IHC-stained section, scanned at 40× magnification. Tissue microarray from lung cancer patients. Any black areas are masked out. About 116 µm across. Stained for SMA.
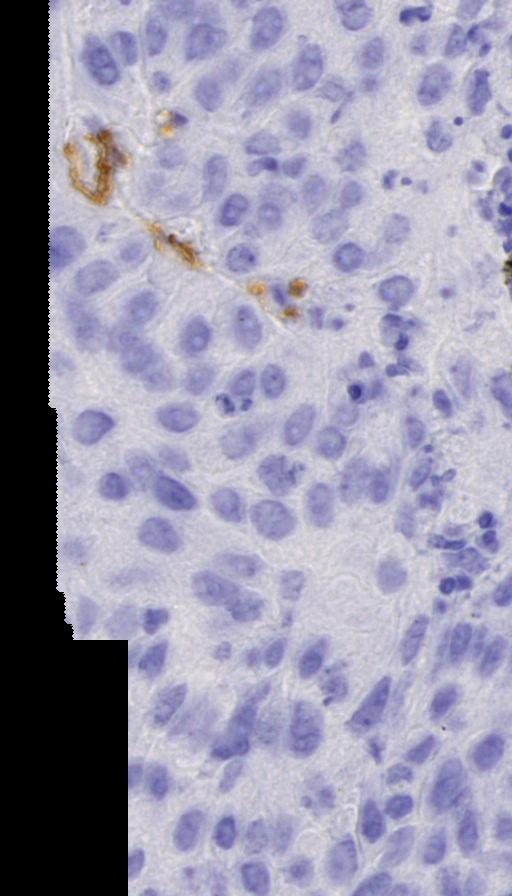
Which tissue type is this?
Tumor.